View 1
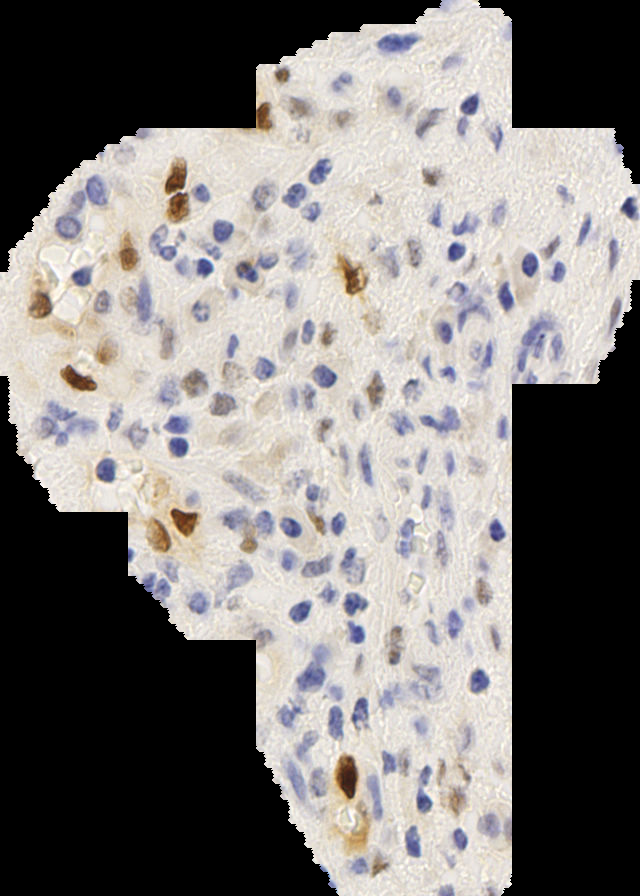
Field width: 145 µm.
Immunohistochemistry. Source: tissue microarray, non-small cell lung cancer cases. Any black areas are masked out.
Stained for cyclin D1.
The field consists mainly of stroma.
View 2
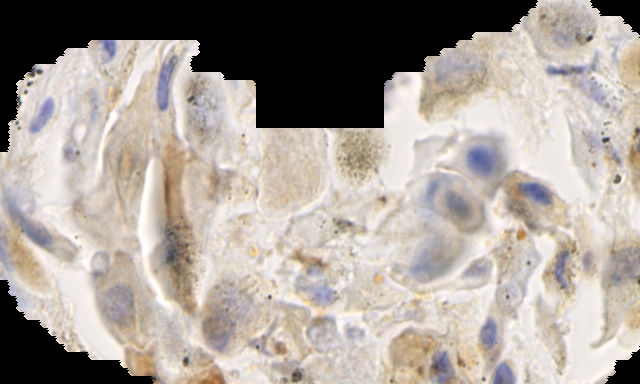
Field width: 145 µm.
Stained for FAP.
Predominantly tumor tissue.